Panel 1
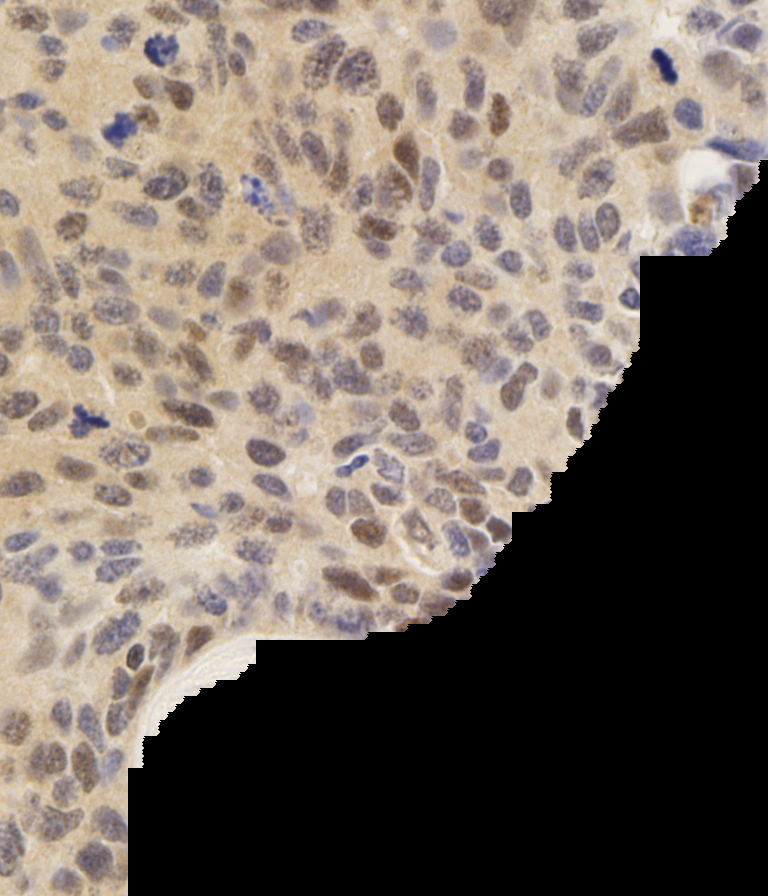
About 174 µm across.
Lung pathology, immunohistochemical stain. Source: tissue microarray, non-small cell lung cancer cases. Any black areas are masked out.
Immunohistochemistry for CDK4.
The field consists mainly of tumor tissue.
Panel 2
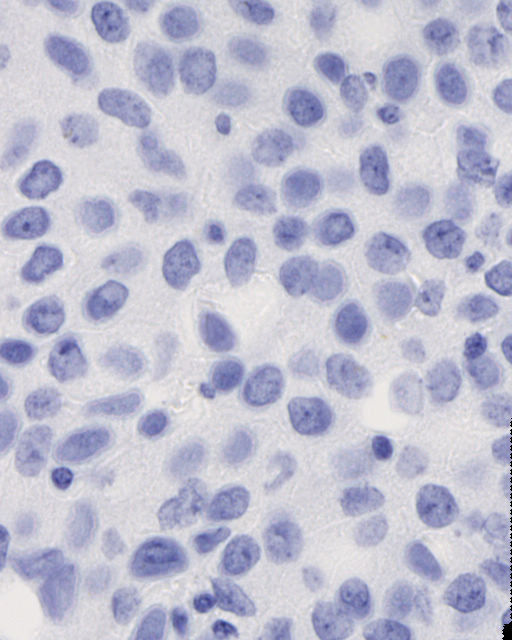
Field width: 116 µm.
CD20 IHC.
Tissue type: tumor tissue.